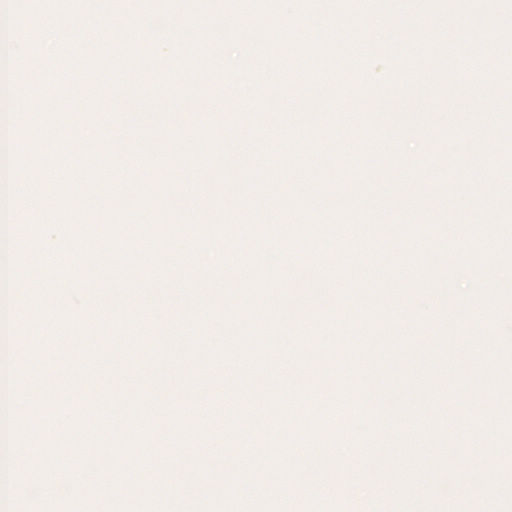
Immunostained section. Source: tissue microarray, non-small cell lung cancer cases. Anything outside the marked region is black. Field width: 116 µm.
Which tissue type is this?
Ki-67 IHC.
Background.